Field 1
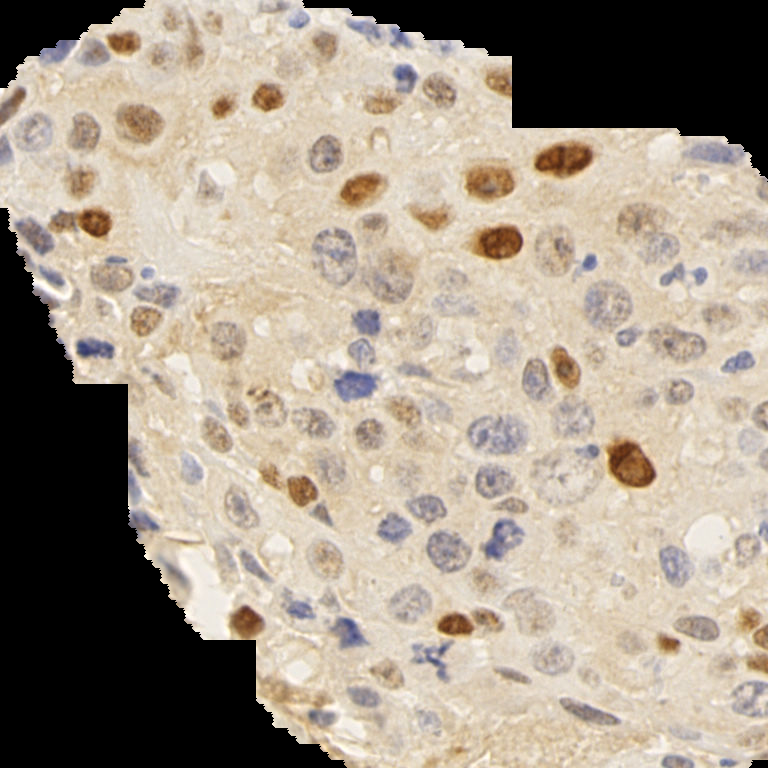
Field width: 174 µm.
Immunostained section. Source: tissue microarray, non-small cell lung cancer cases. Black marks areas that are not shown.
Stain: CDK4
Tissue: tumor
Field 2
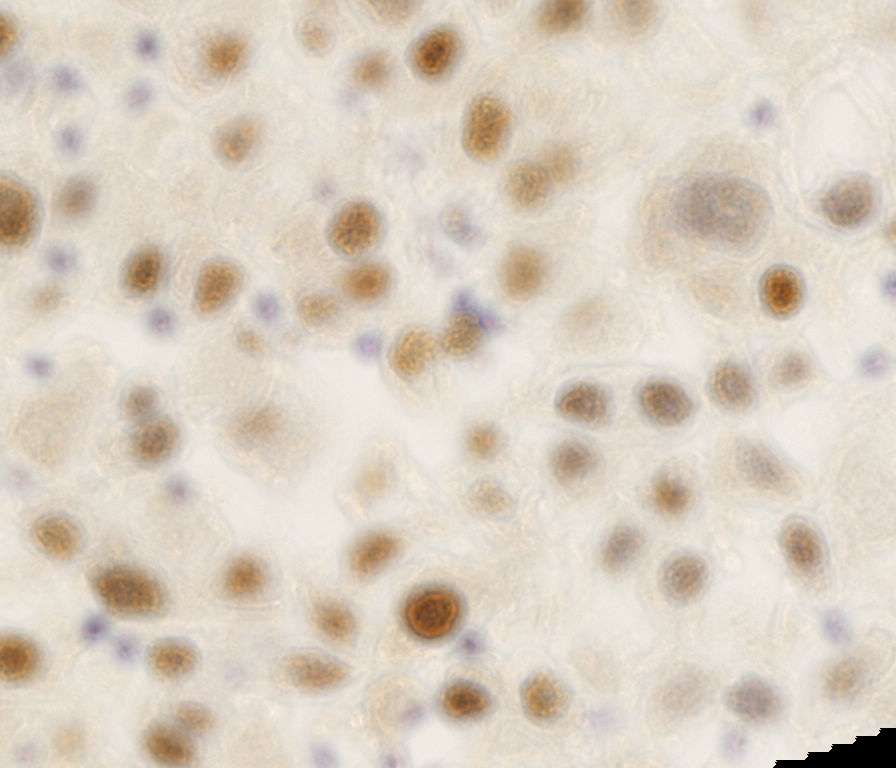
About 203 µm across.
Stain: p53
Tissue: tumor